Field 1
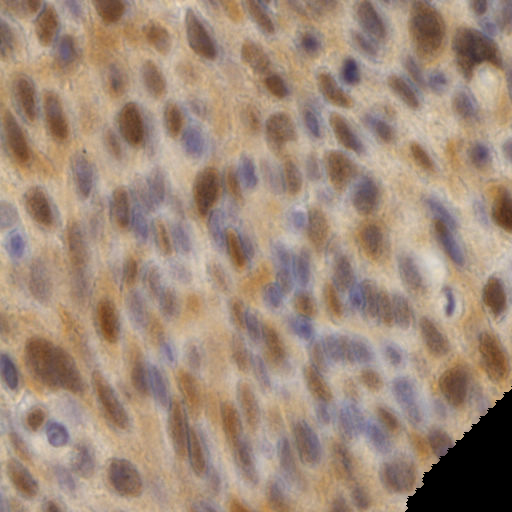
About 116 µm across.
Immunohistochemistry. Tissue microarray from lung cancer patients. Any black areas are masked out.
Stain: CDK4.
The field consists mainly of tumor.
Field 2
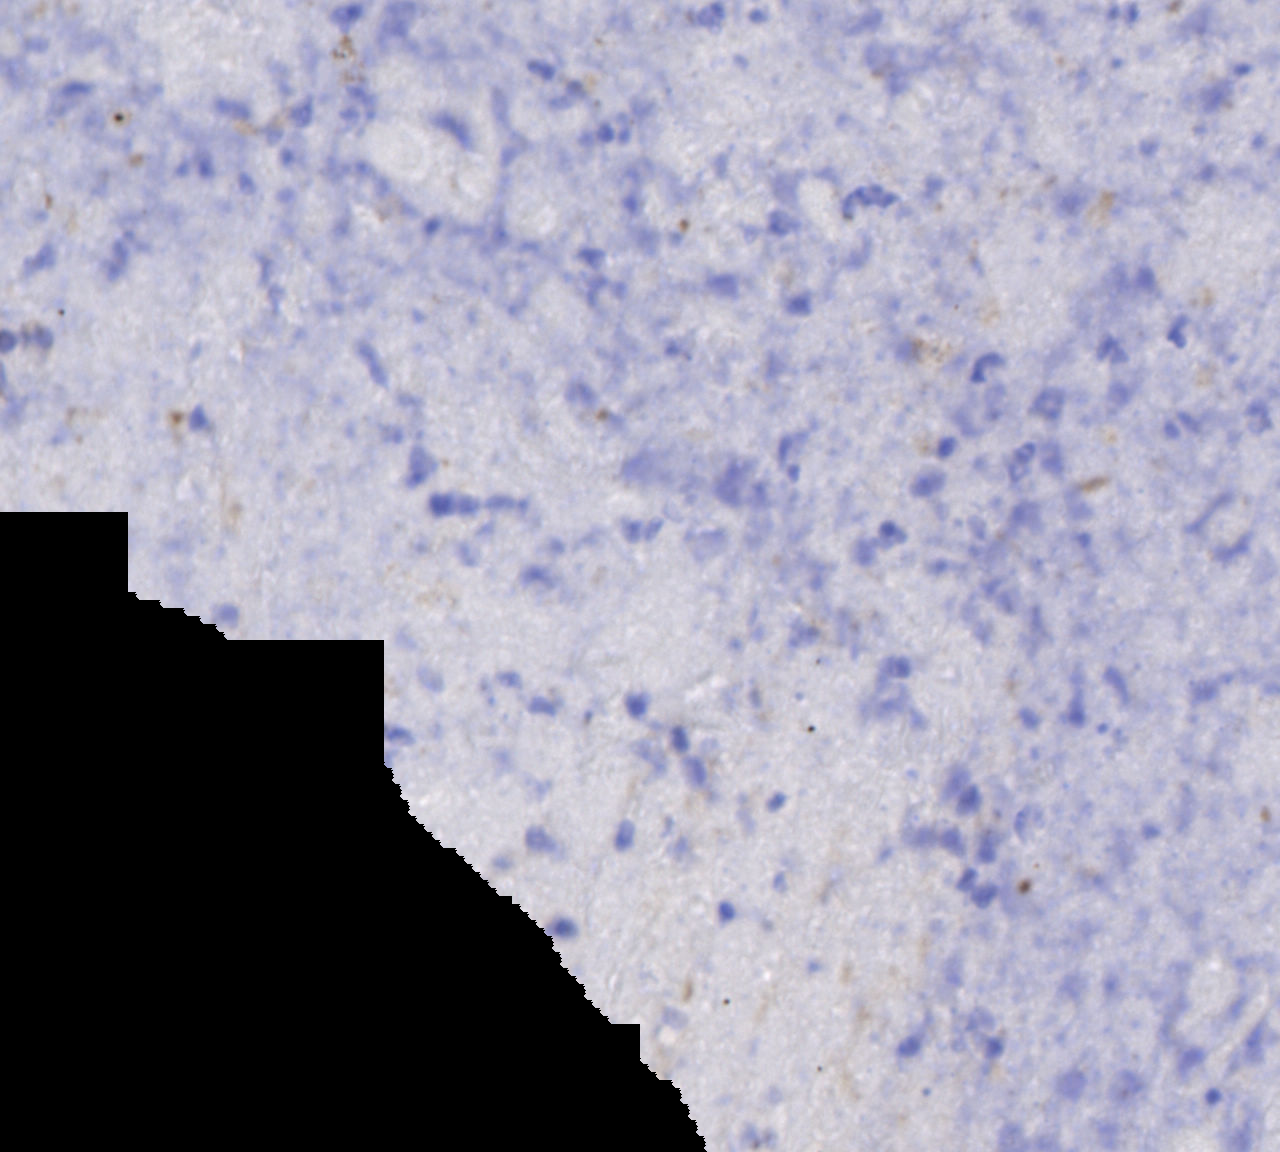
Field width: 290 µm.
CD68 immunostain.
The field consists mainly of necrosis.
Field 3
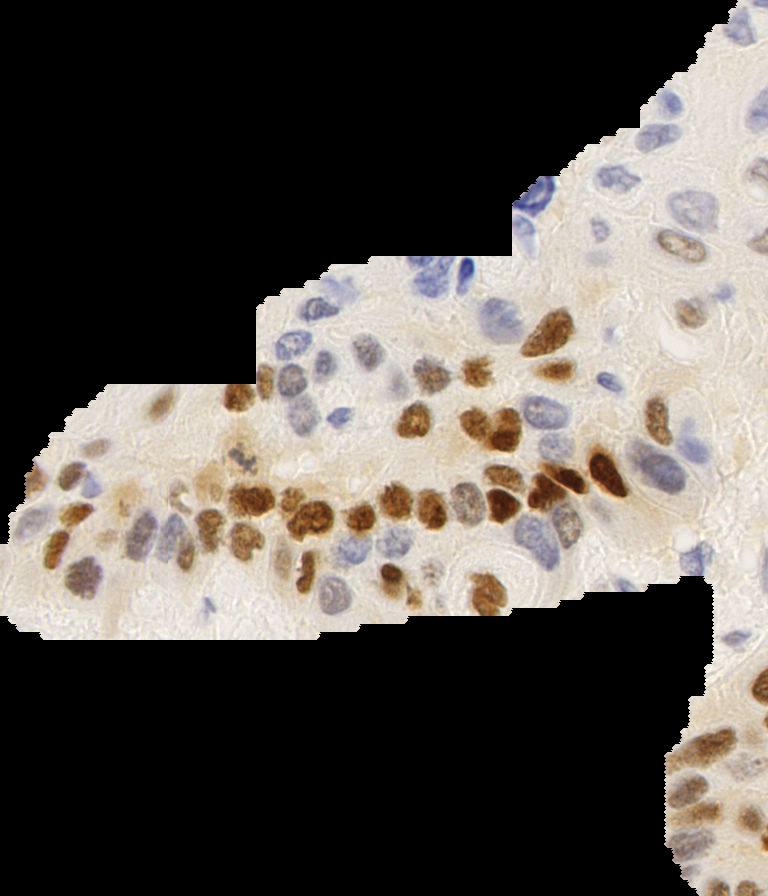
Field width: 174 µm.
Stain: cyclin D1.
Tissue type: tumor.
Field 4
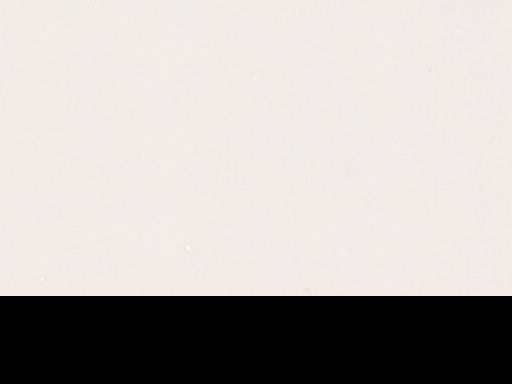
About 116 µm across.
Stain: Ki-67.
Background.